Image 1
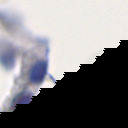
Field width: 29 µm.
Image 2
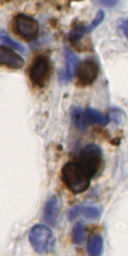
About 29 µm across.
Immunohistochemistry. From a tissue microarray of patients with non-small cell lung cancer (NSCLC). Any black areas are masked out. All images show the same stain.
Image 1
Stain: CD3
Tissue: alveoli
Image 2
Tissue: alveoli